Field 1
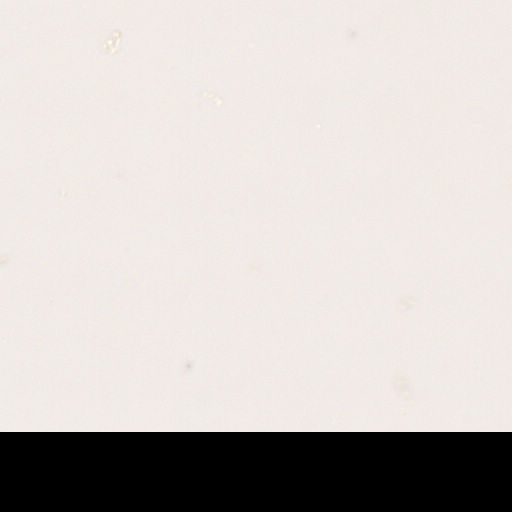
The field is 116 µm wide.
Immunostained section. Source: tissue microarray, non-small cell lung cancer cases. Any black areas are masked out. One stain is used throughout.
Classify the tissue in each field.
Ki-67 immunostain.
Background.
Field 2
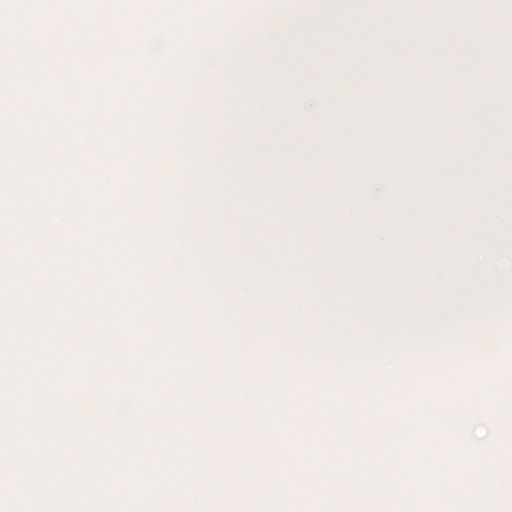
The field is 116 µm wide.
Background.